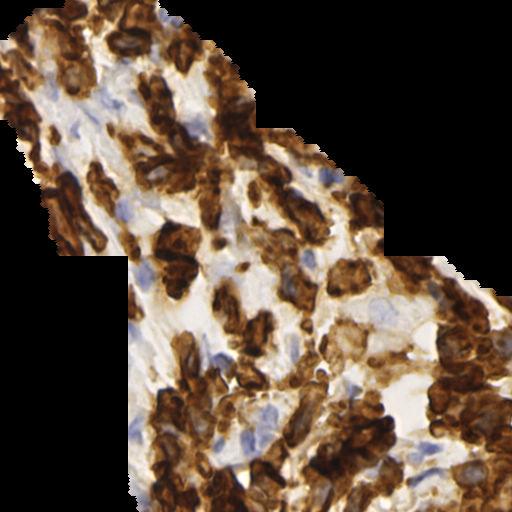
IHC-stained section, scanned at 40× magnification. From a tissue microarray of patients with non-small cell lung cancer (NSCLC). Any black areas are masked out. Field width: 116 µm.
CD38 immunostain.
This field shows immune cells.